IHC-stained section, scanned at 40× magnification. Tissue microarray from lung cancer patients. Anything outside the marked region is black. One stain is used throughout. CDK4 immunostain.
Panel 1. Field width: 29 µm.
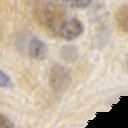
This field shows tumor cells.
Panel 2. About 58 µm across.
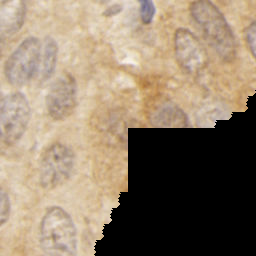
Predominantly tumor cells.